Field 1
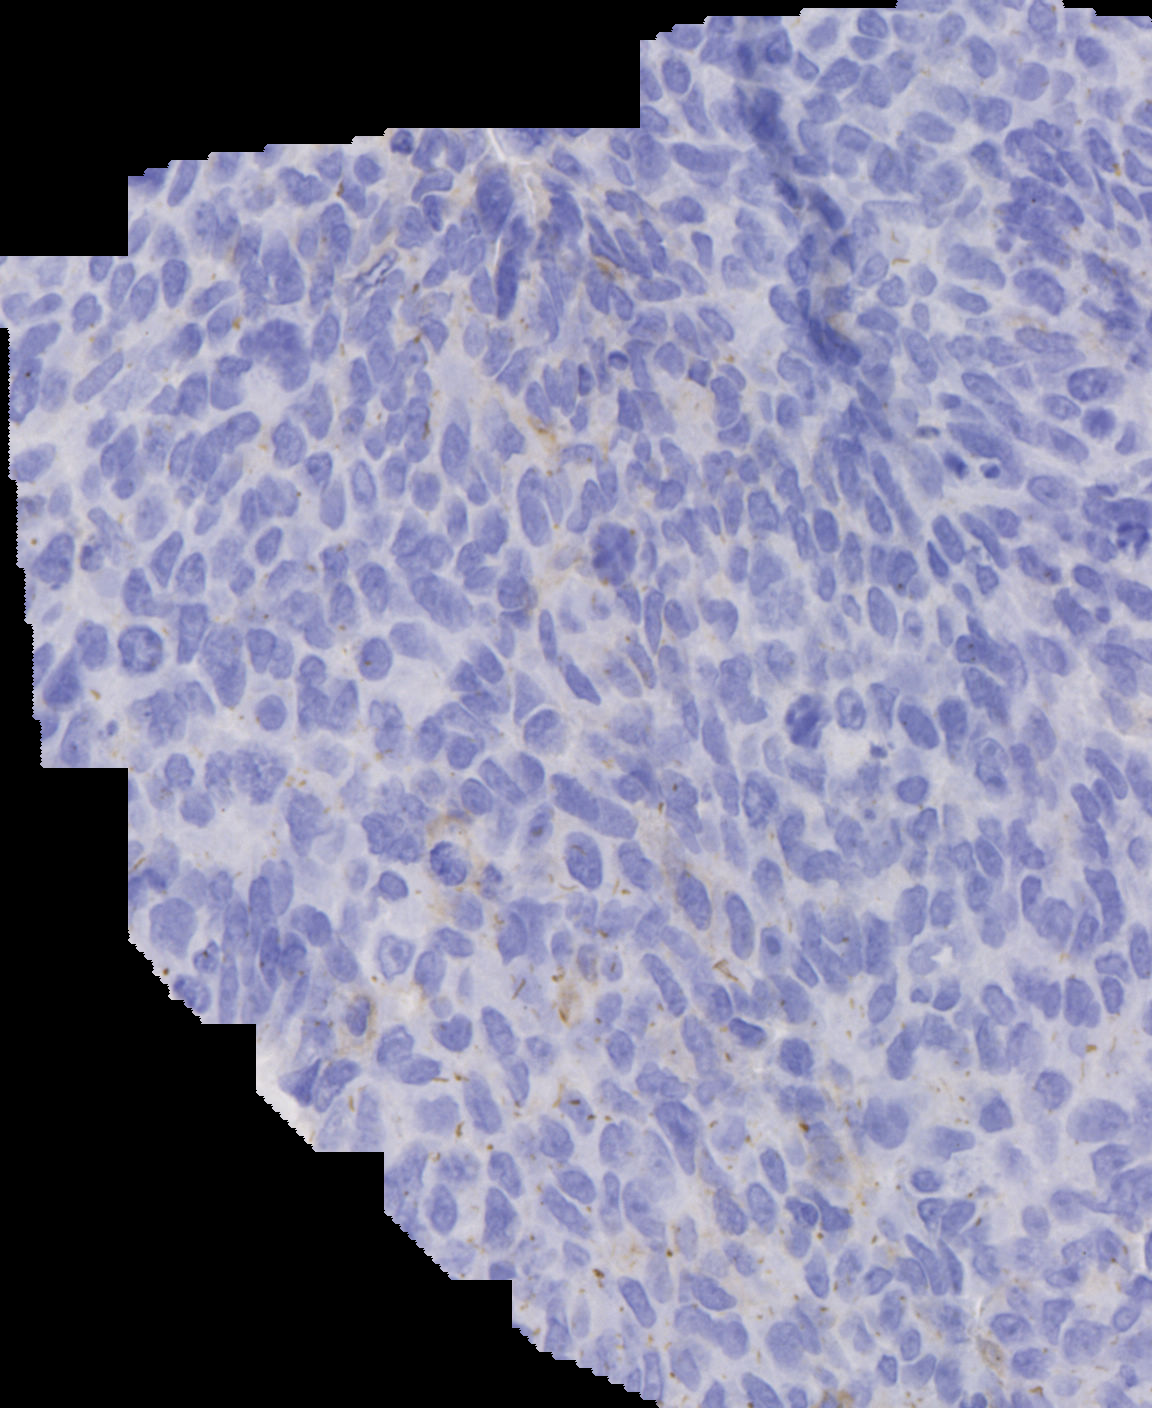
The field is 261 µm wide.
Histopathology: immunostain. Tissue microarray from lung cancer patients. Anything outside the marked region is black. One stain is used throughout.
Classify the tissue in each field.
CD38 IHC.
Tumor.
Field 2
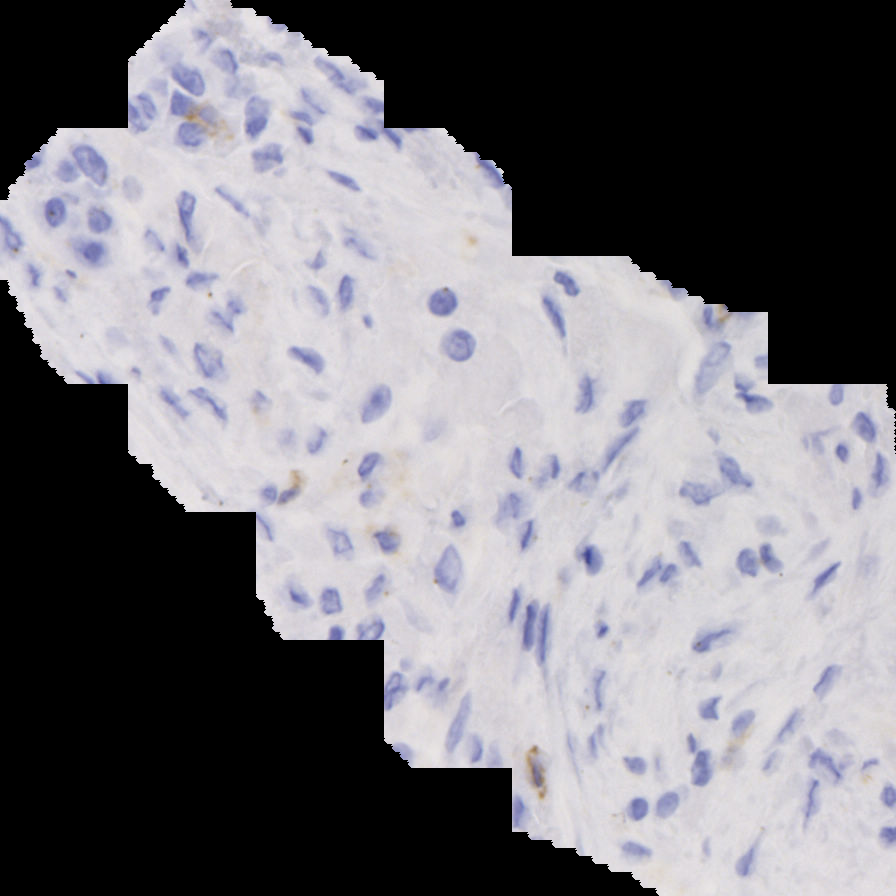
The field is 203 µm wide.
Stromal tissue.
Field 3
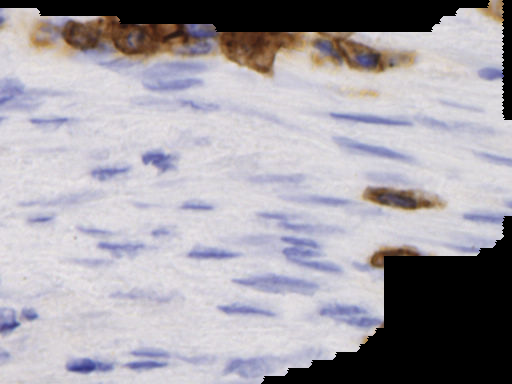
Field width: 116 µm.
Stromal tissue.